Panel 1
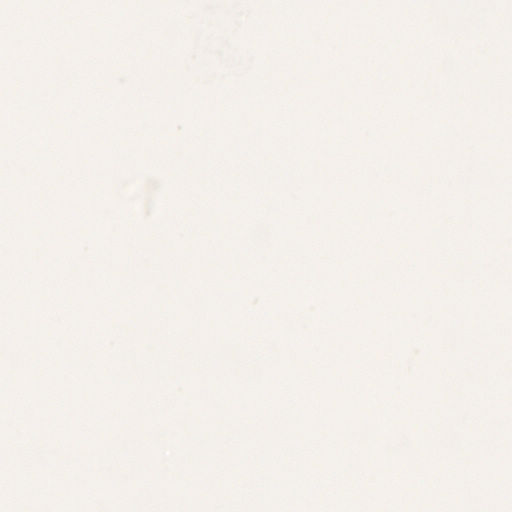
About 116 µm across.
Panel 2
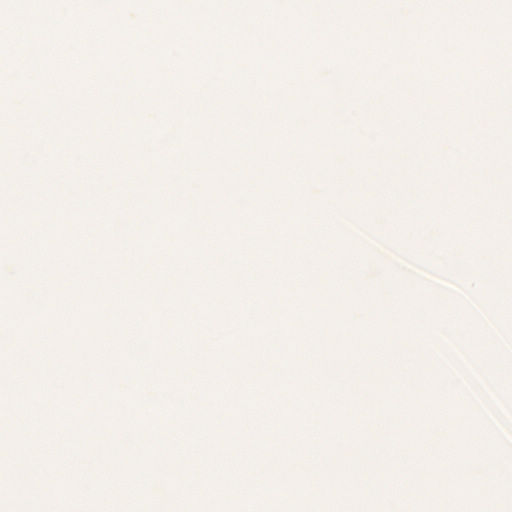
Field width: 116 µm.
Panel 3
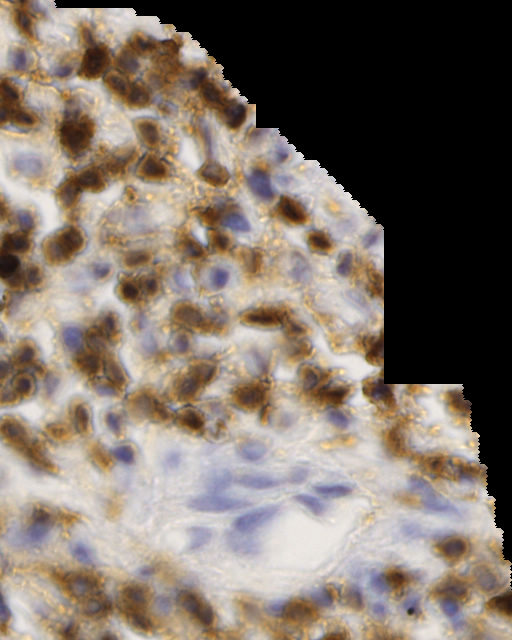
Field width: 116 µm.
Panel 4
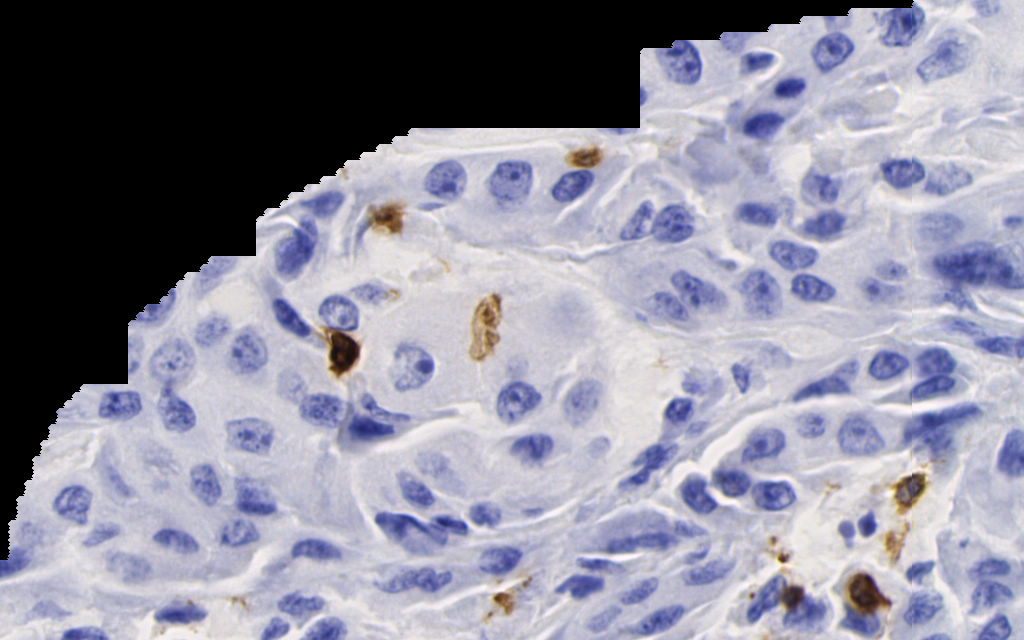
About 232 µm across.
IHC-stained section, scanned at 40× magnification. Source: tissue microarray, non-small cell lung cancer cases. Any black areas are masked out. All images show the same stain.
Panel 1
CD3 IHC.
{"tissue": "background"}
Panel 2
{"tissue": "background"}
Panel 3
{"tissue": "immune cells"}
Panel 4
{"tissue": "tumor"}